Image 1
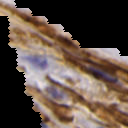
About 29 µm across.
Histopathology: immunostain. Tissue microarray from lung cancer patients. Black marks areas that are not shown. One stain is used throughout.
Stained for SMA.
{"tissue": "stroma"}
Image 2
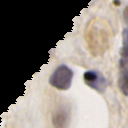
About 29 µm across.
{"tissue": "alveoli"}
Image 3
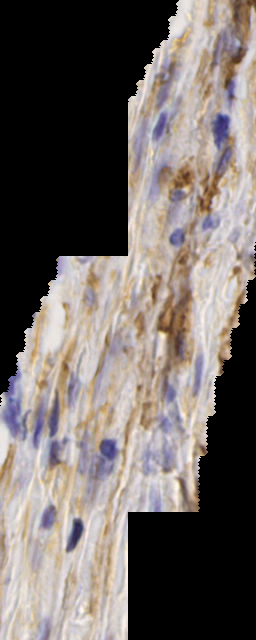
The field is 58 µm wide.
{"tissue": "stroma"}
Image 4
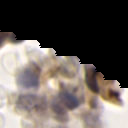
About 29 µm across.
{"tissue": "alveoli"}
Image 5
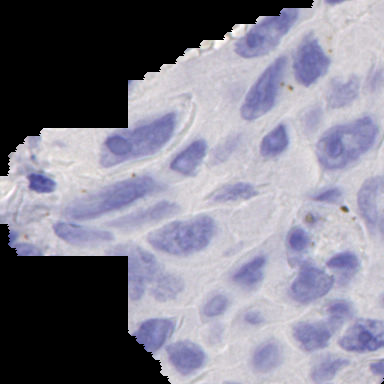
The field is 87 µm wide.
{"tissue": "tumor"}
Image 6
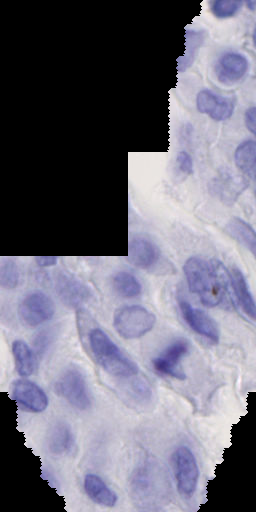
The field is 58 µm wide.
{"tissue": "tumor"}